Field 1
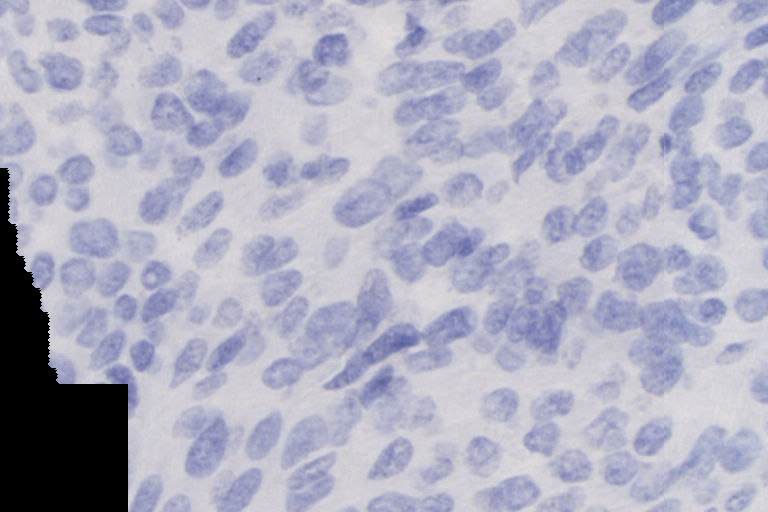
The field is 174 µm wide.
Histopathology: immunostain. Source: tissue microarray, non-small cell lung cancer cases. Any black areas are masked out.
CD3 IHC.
Tumor cells.
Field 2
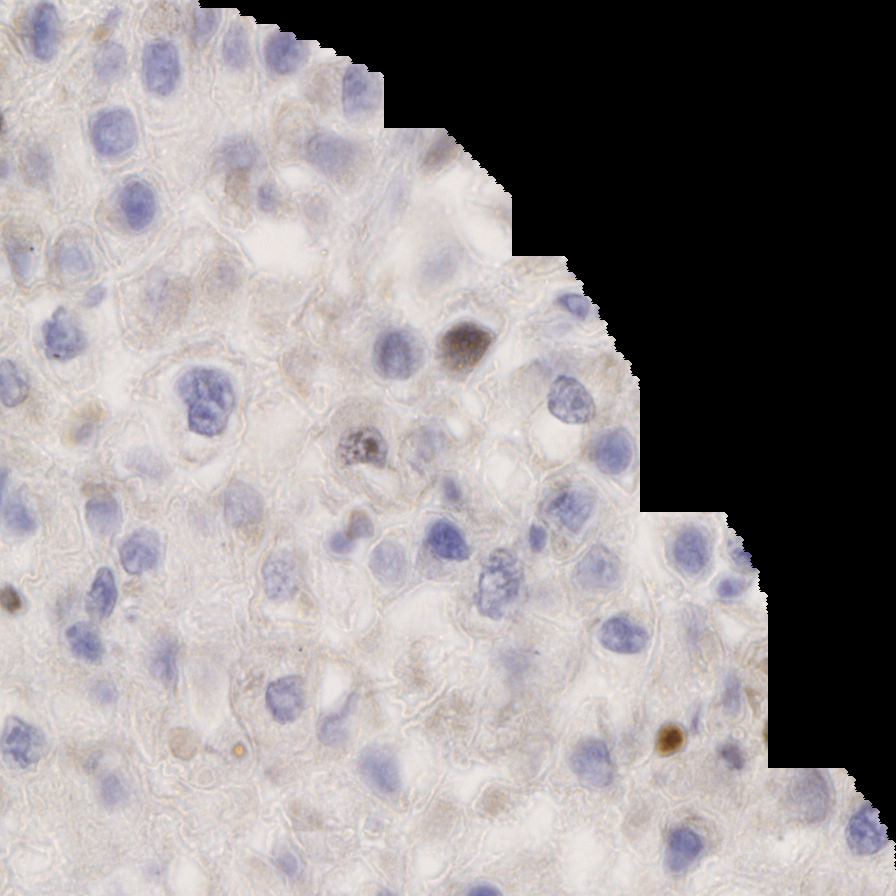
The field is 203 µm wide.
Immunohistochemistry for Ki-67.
This field shows tumor cells.
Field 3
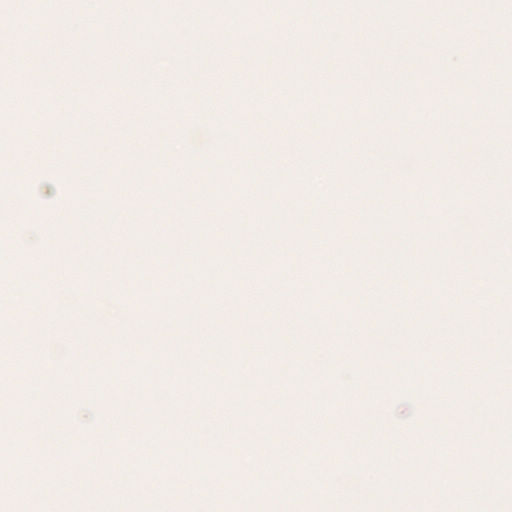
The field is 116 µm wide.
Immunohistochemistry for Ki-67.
Tissue type: background.